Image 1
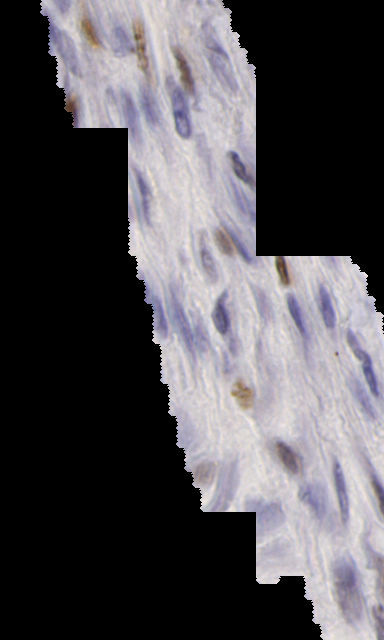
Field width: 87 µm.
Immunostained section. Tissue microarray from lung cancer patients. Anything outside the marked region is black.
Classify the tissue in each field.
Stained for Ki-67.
Stromal tissue.
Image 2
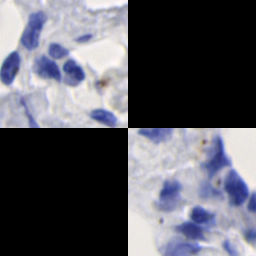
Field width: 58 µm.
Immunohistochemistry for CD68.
Alveoli.
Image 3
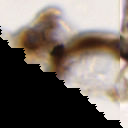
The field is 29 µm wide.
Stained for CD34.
Alveoli.
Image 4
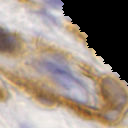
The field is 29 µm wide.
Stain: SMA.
Stromal tissue.
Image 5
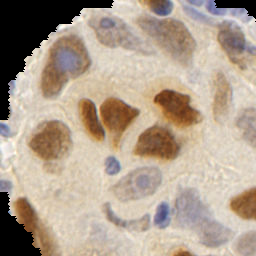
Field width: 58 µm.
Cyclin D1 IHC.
Tumor cells.
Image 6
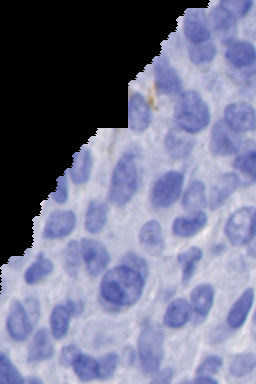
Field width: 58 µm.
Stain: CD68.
Tumor cells.